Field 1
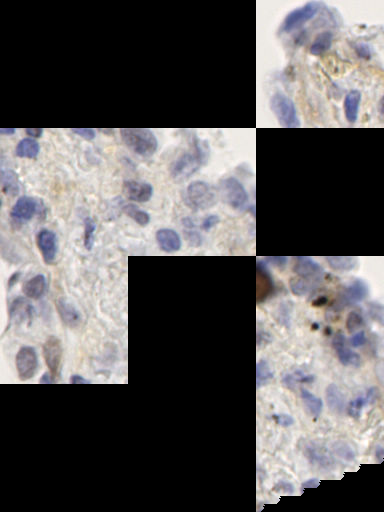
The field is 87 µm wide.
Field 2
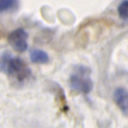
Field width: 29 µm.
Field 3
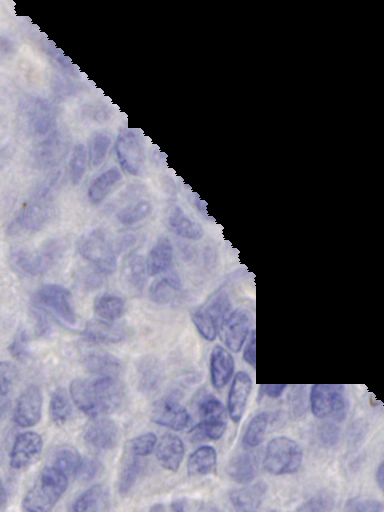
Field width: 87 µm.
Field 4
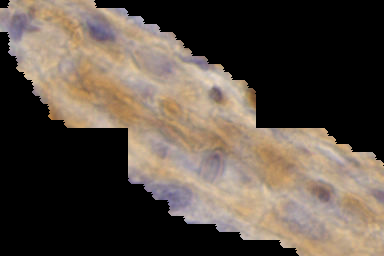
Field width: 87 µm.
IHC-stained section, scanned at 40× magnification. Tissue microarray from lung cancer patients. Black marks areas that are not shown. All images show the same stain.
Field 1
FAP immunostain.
Alveolar tissue.
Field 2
The region was marked as alveolar tissue.
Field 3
Predominantly tumor.
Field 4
Predominantly stroma.